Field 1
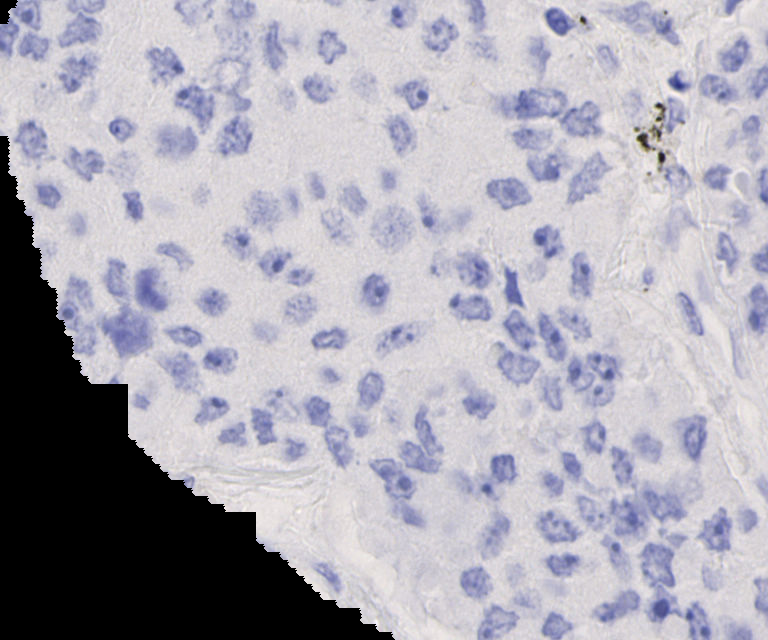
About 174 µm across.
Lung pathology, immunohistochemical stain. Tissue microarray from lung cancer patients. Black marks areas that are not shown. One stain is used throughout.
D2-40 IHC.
{"tissue": "tumor"}
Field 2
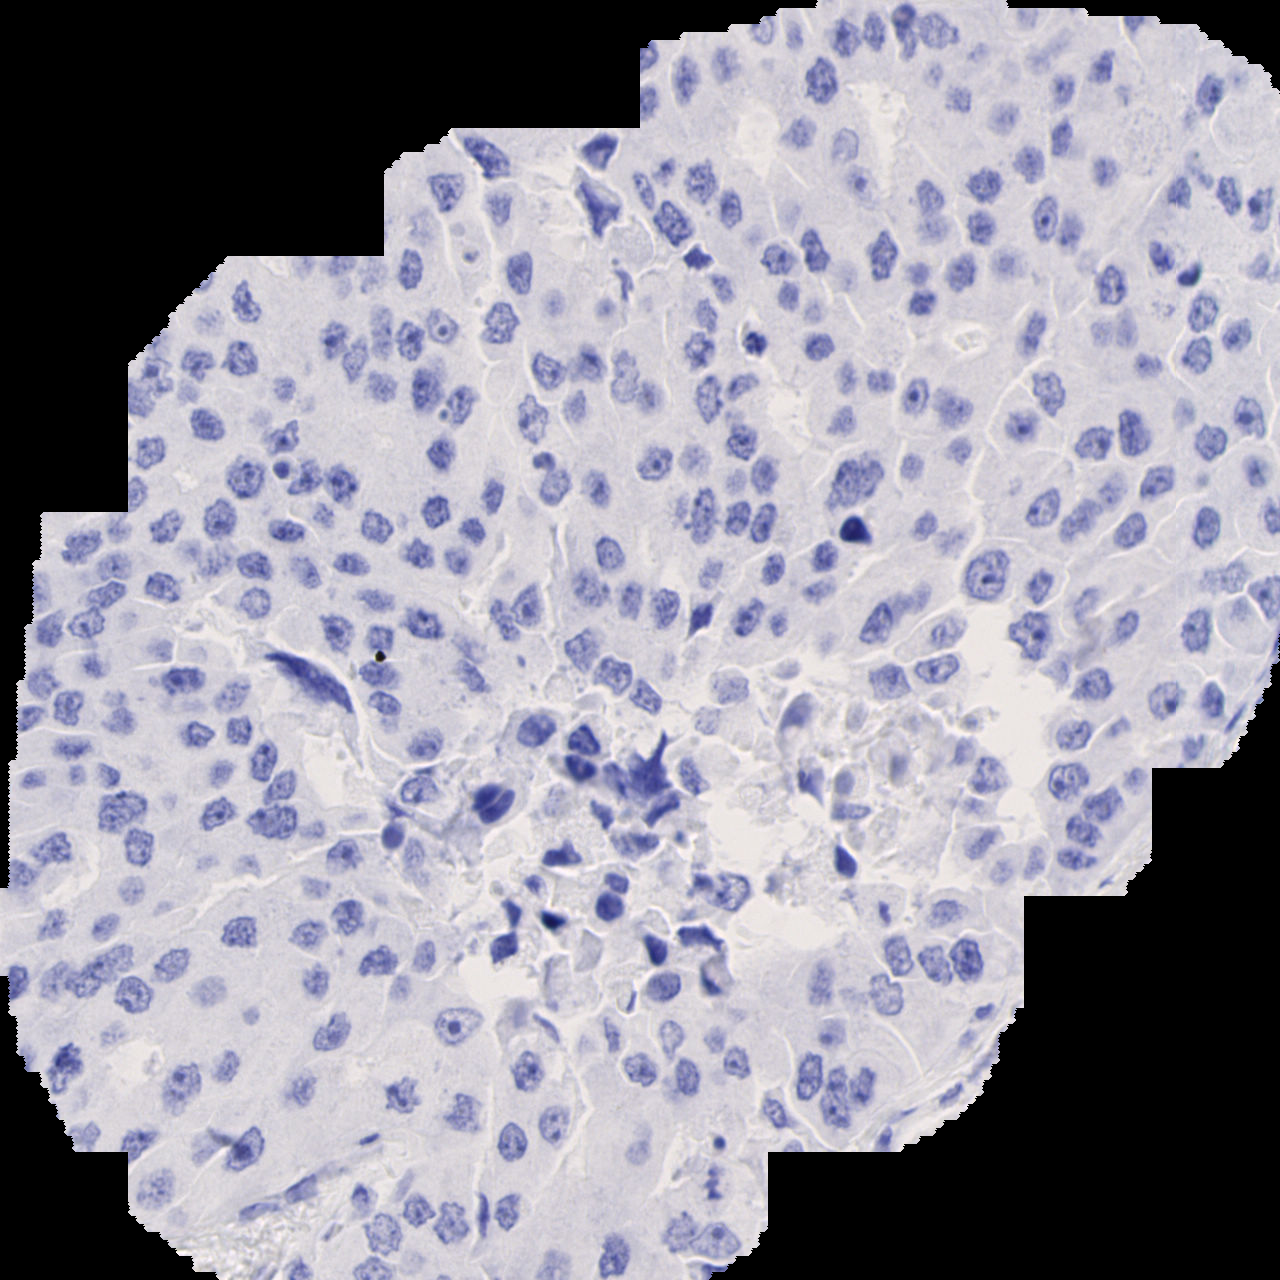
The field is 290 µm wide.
{"tissue": "tumor"}
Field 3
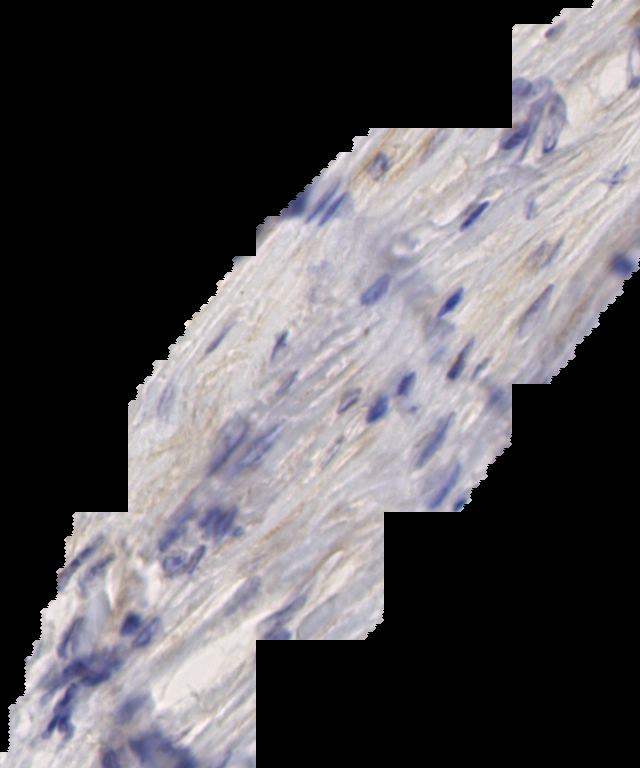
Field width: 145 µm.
{"tissue": "stroma"}